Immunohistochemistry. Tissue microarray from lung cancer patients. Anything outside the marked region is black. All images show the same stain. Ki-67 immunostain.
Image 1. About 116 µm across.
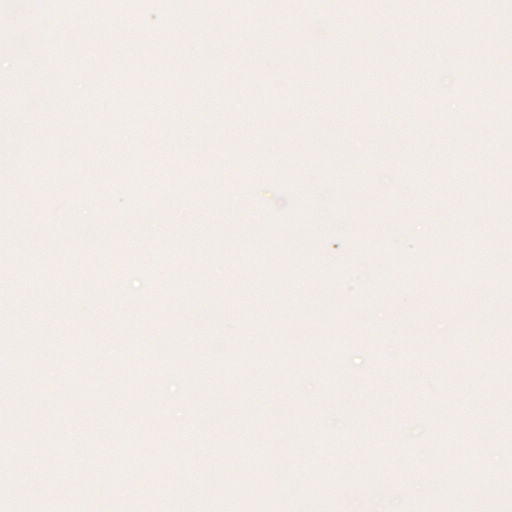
{"tissue": "background"}
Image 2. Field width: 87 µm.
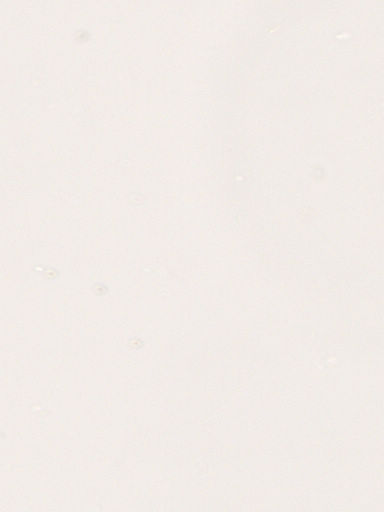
{"tissue": "background"}
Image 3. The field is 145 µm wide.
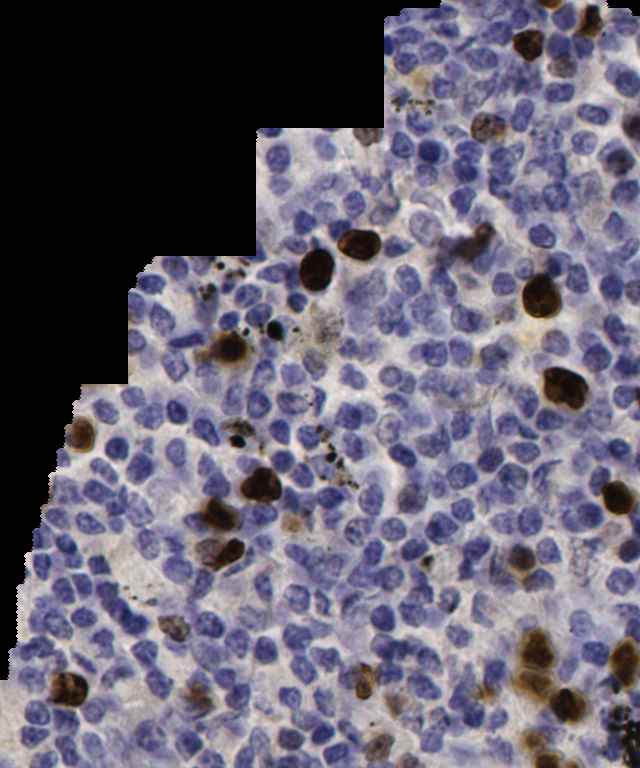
{"tissue": "immune cells"}